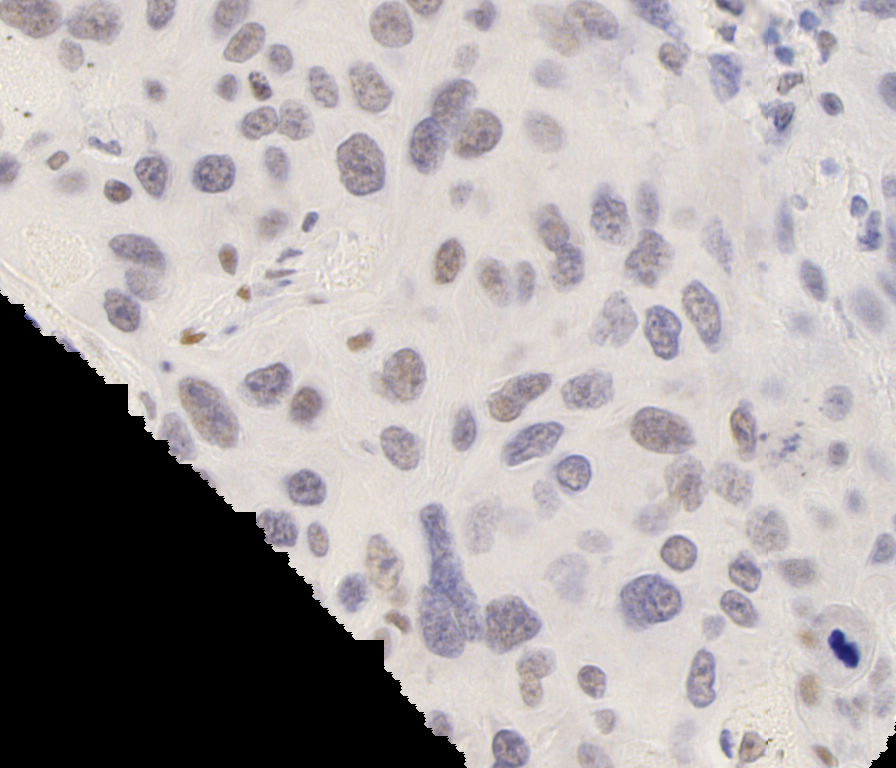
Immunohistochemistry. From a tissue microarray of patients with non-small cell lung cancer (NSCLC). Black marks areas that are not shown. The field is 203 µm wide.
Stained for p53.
Tissue type: tumor.